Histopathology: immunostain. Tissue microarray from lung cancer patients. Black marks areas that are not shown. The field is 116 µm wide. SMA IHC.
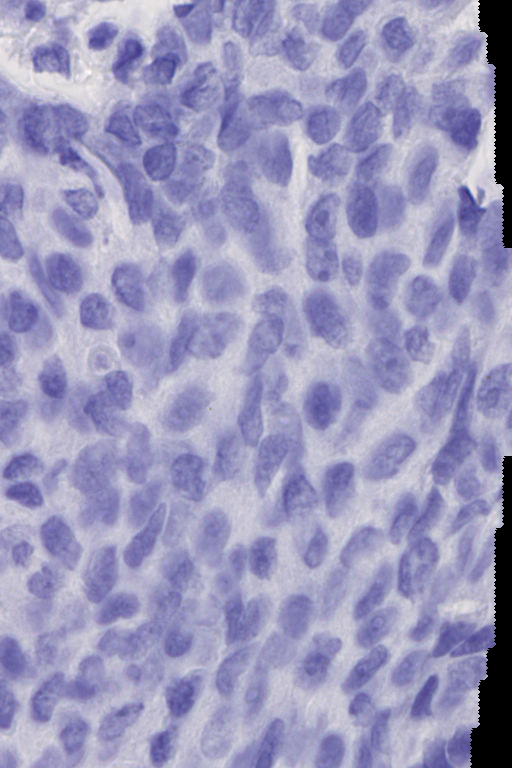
{"tissue": "tumor"}